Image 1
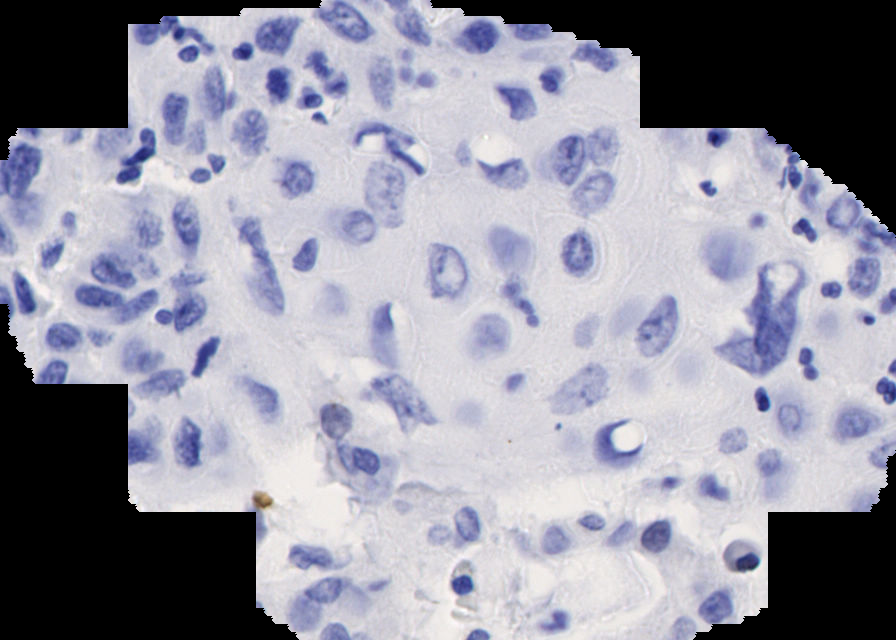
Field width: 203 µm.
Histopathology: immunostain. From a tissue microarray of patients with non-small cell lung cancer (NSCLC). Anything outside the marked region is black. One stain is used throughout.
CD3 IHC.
Tumor cells.
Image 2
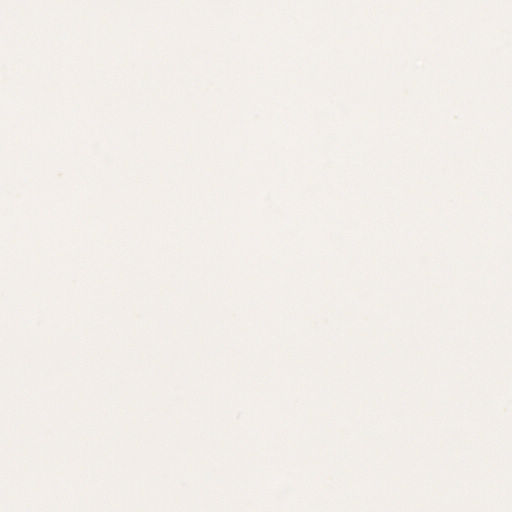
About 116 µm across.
Background.
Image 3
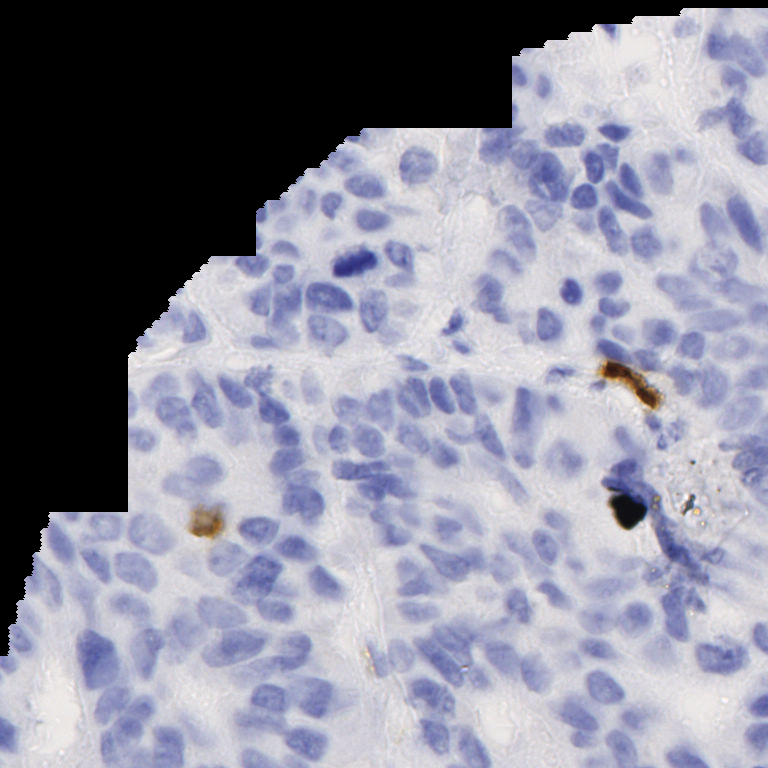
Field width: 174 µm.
The field consists mainly of tumor cells.
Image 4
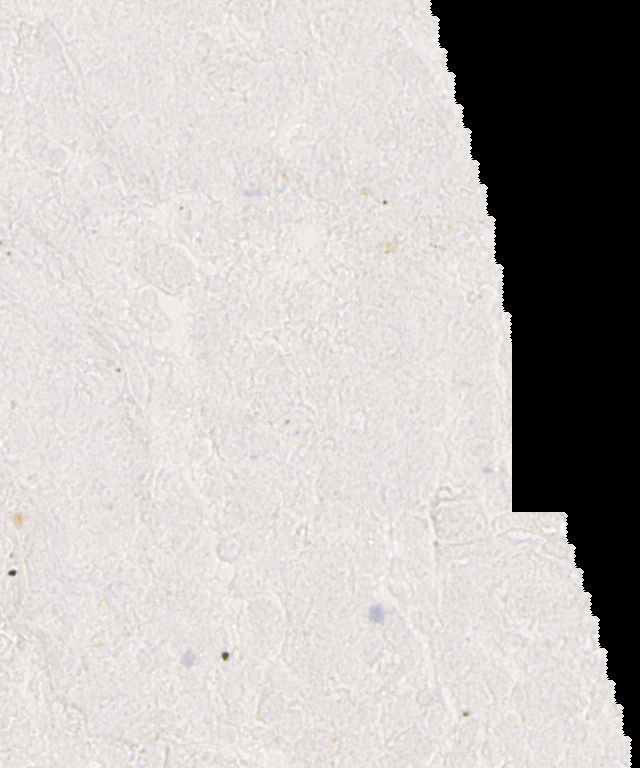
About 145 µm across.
Predominantly necrotic tissue.
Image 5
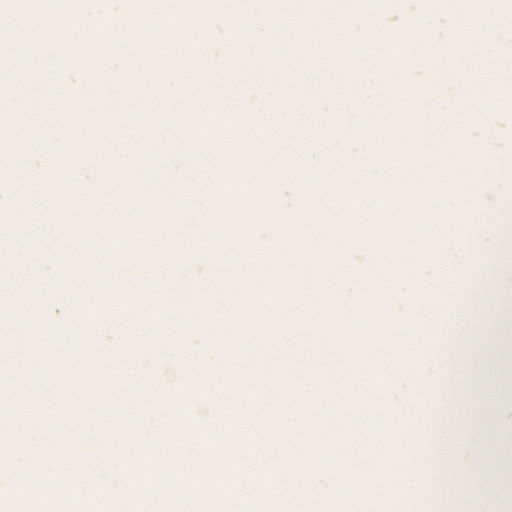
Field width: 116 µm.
Background.